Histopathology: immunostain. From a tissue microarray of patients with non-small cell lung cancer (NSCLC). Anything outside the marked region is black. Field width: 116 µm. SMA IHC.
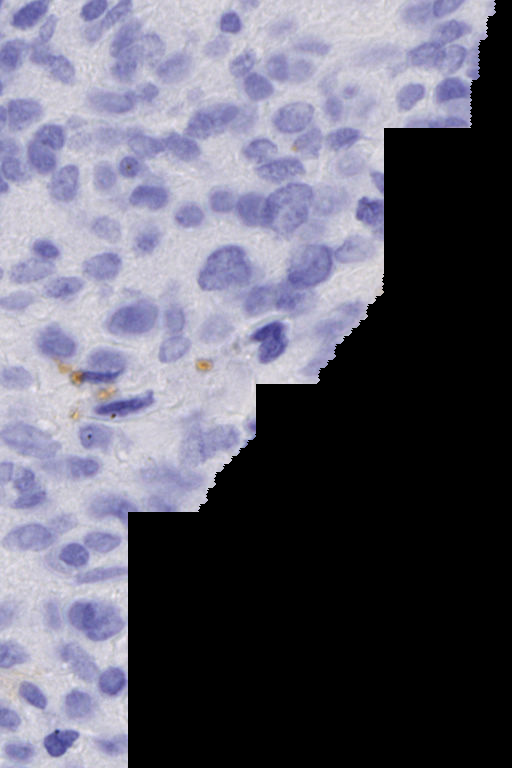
Tumor tissue.